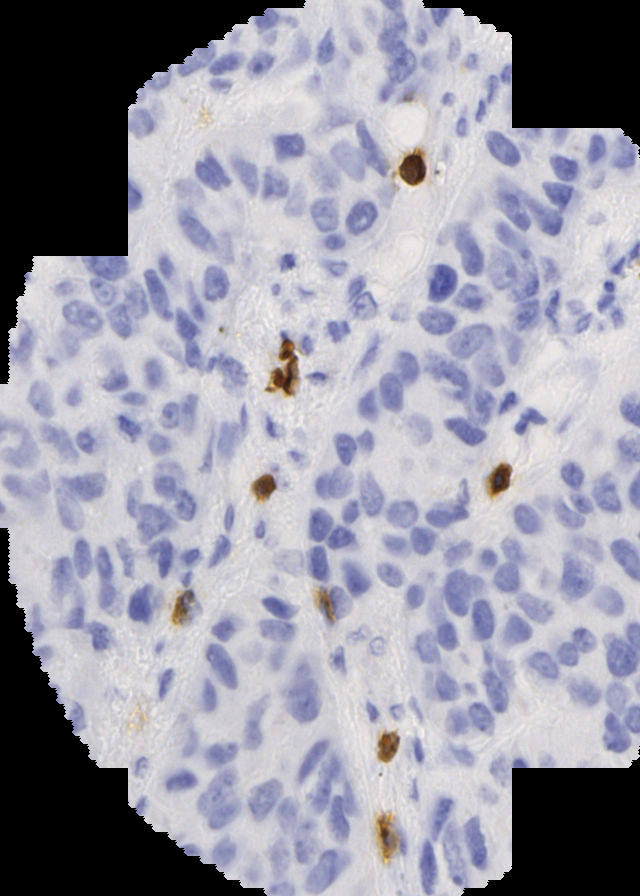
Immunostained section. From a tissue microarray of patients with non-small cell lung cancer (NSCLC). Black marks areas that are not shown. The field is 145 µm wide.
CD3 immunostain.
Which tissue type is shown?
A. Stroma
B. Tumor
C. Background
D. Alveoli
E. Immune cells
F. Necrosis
B. Tumor